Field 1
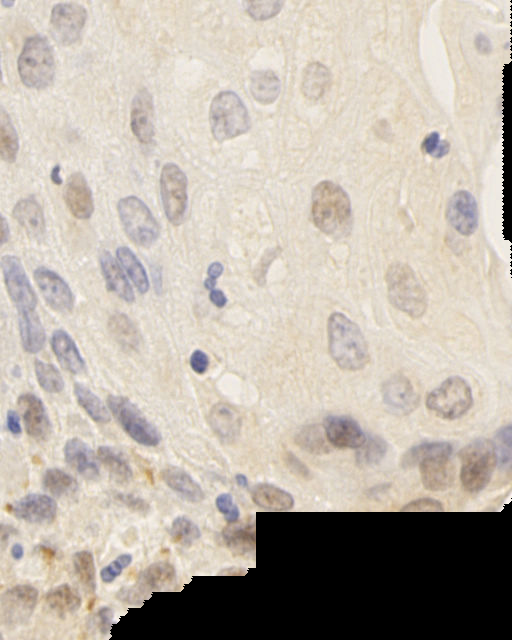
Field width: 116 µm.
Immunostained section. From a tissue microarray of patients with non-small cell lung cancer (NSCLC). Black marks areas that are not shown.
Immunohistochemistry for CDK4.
This field shows tumor tissue.
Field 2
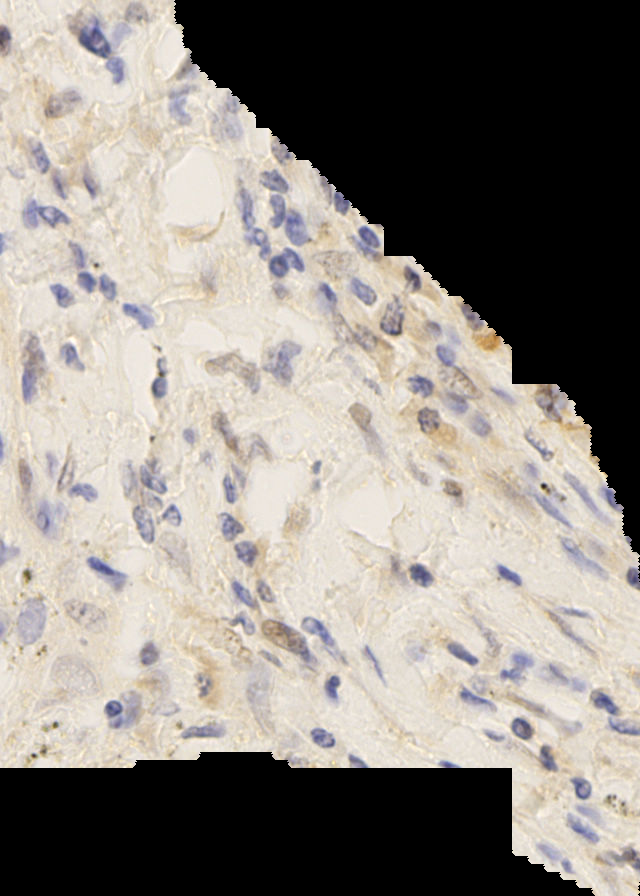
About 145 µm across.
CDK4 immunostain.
Predominantly stromal tissue.
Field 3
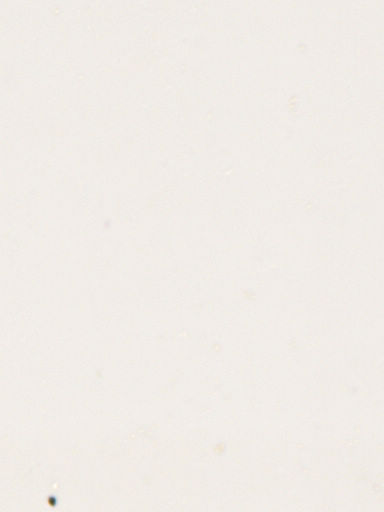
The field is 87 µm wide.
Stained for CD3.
Tissue type: background.